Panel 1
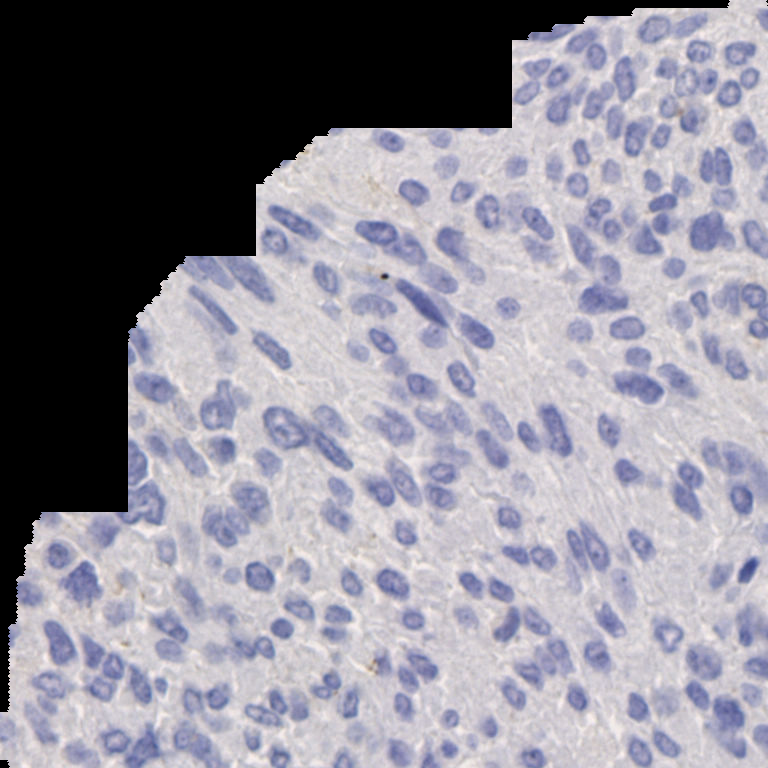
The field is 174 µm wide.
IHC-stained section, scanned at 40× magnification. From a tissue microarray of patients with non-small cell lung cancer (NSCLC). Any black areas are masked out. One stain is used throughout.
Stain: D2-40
Tissue: tumor
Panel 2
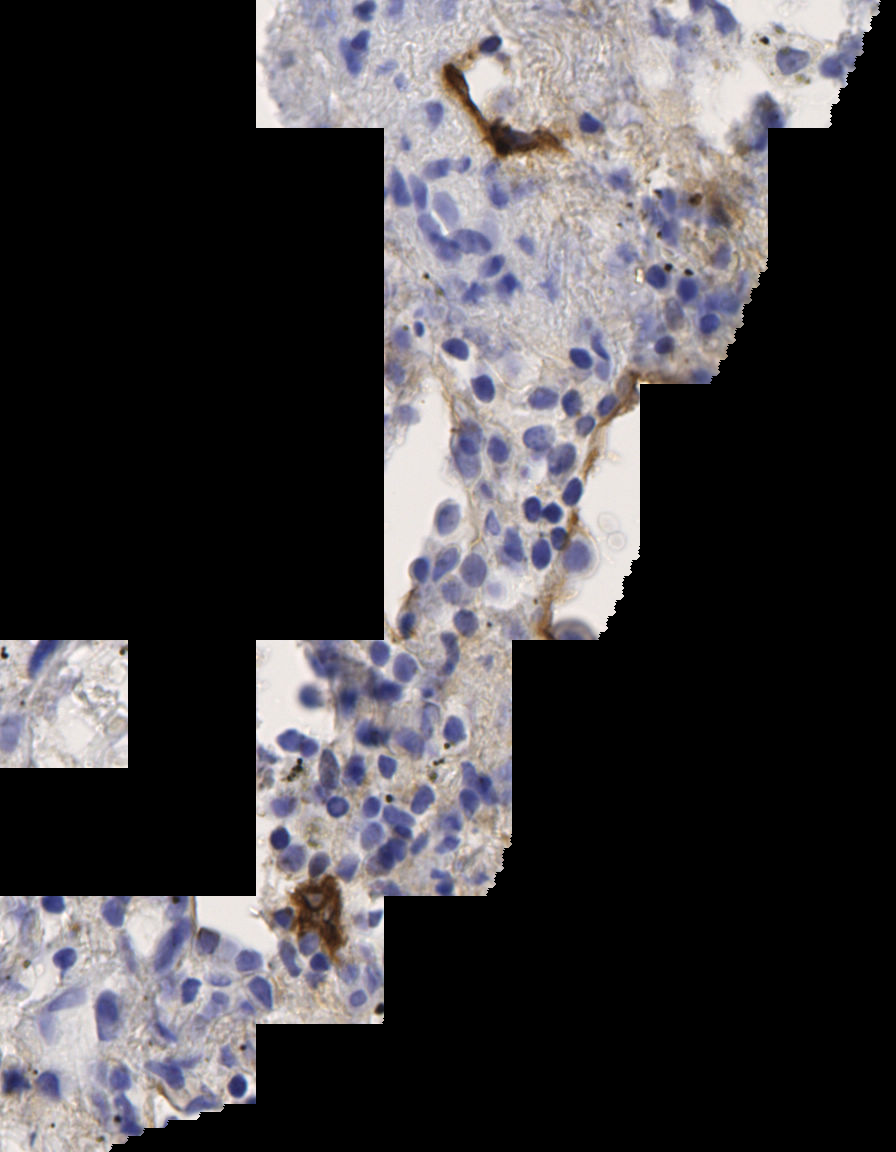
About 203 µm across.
Tissue: alveoli